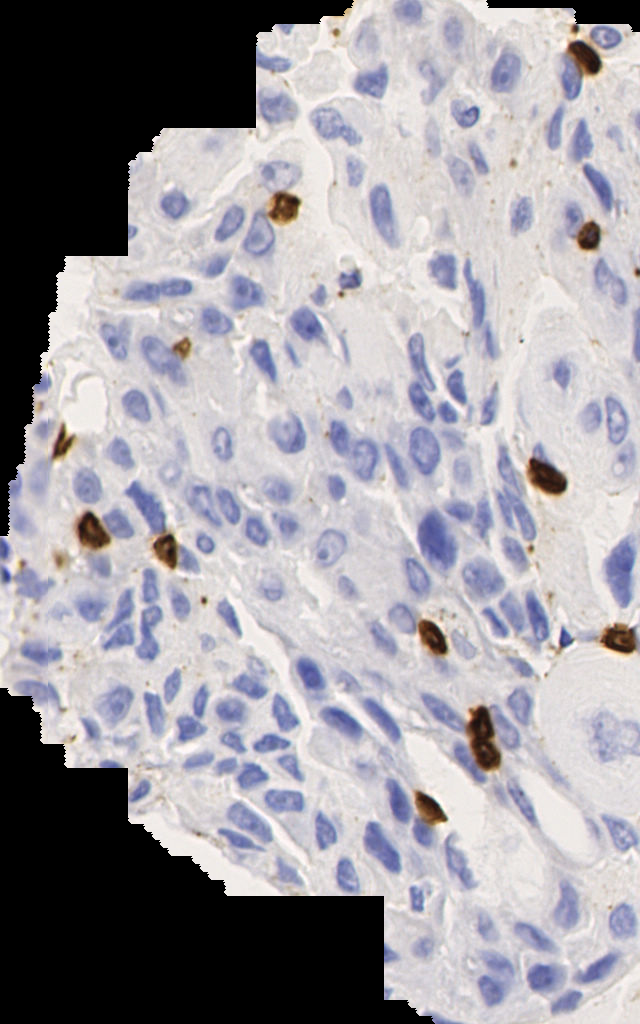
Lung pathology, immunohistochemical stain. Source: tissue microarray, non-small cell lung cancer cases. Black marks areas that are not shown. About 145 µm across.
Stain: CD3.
{"tissue": "tumor"}